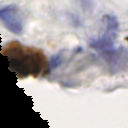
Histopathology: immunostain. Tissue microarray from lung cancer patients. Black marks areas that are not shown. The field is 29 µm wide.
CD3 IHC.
{"tissue": "alveoli"}